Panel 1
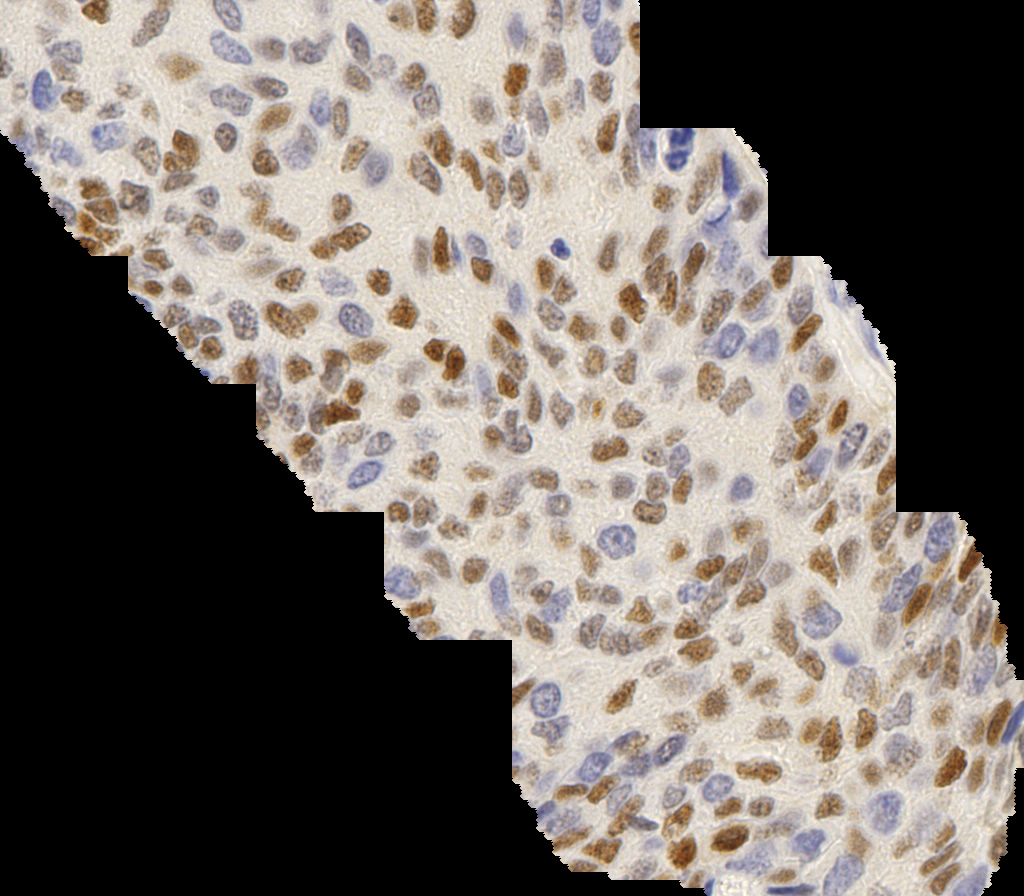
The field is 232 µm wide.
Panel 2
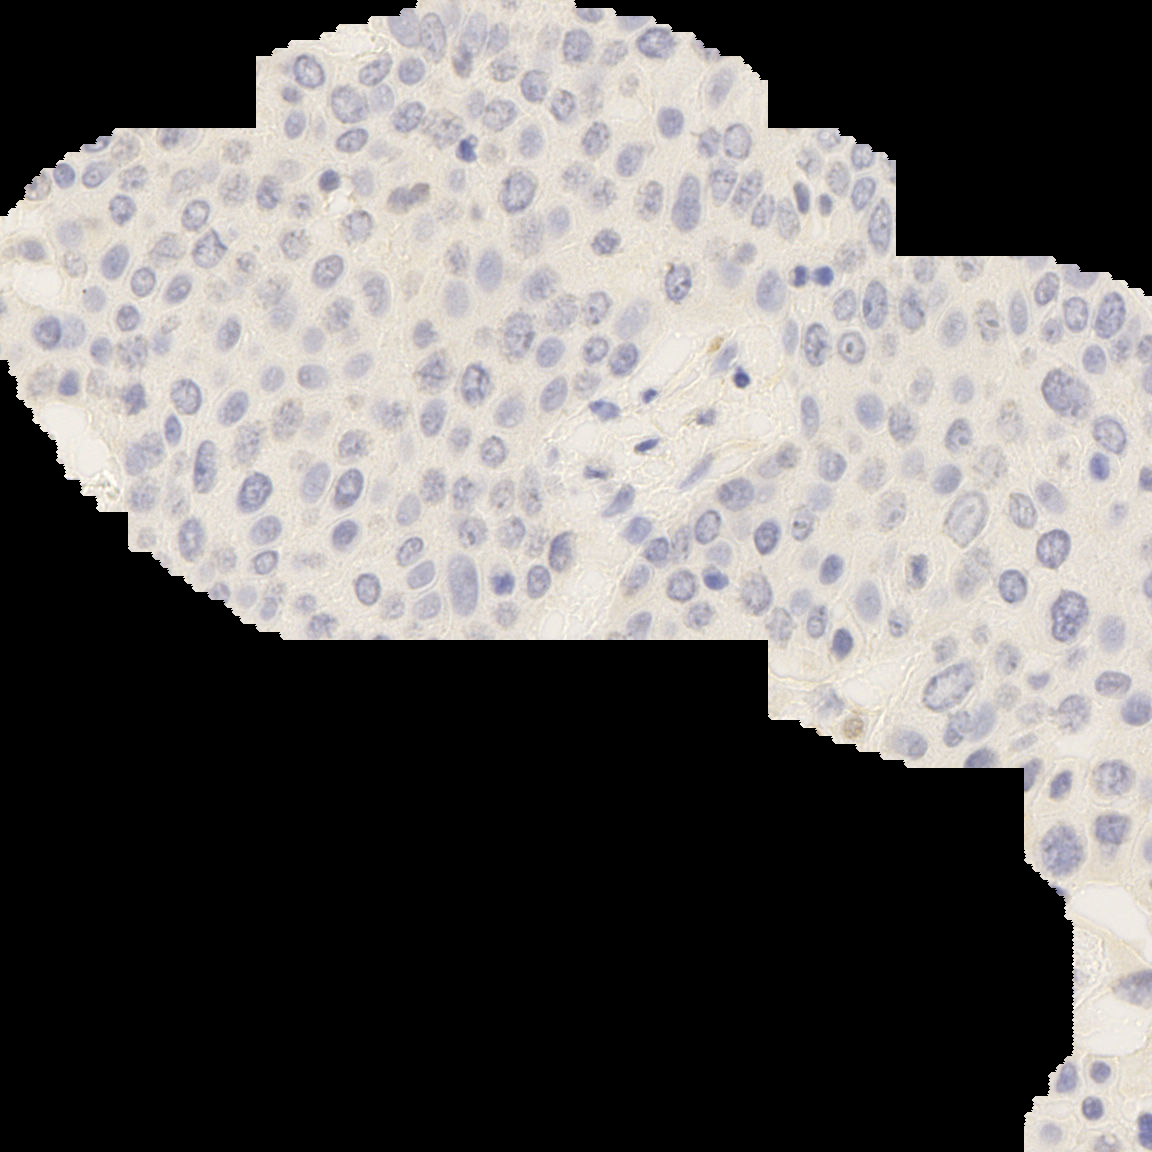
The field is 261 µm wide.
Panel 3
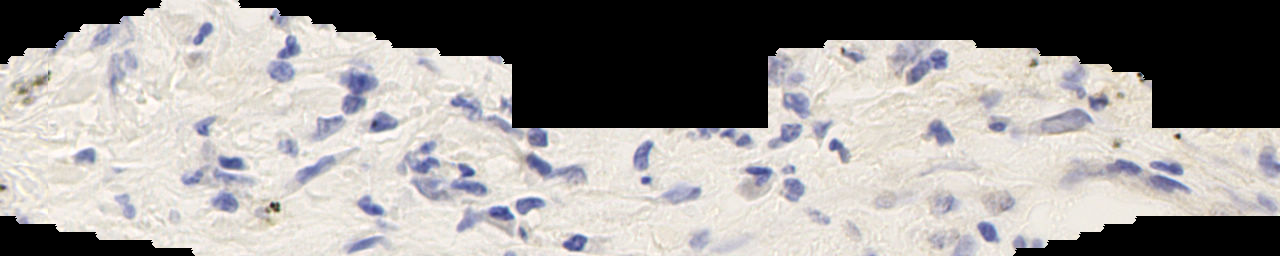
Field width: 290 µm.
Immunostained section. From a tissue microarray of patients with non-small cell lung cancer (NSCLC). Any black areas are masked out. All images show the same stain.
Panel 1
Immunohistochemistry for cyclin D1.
Tumor tissue.
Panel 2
Tumor tissue.
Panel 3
The region was marked as stroma.